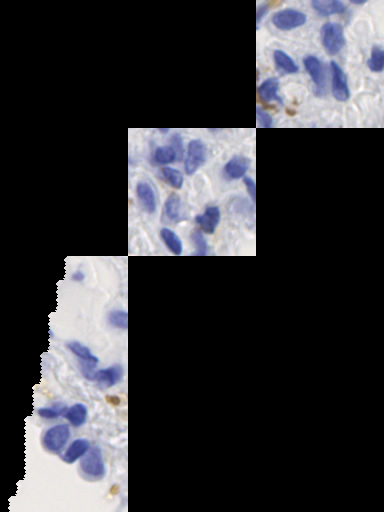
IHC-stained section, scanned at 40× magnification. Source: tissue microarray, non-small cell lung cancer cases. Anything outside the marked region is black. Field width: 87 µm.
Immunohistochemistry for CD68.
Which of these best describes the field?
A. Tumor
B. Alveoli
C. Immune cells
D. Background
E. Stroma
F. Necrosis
B. Alveoli